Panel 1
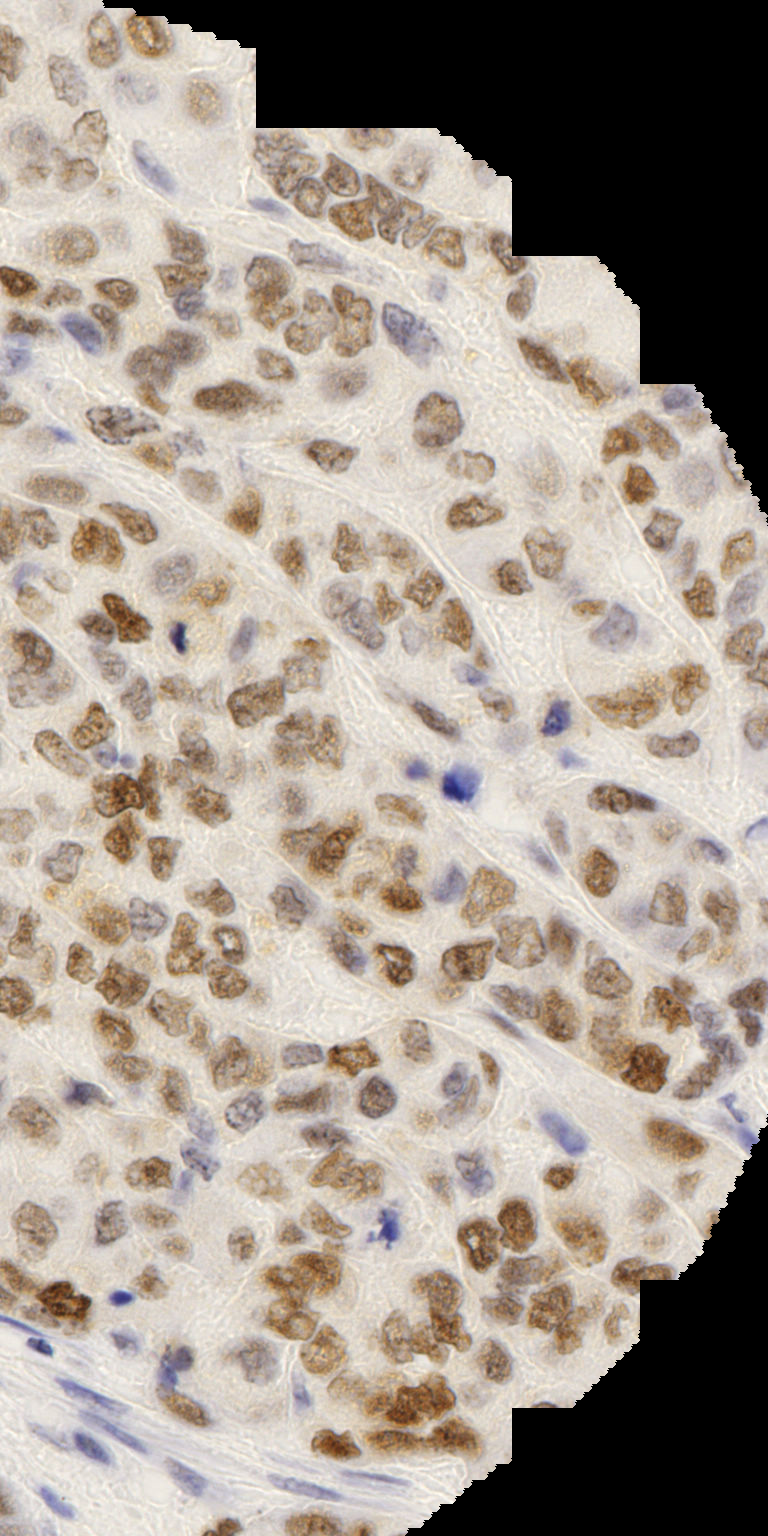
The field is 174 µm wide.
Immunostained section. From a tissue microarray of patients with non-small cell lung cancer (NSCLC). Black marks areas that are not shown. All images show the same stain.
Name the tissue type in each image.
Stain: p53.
Tumor.
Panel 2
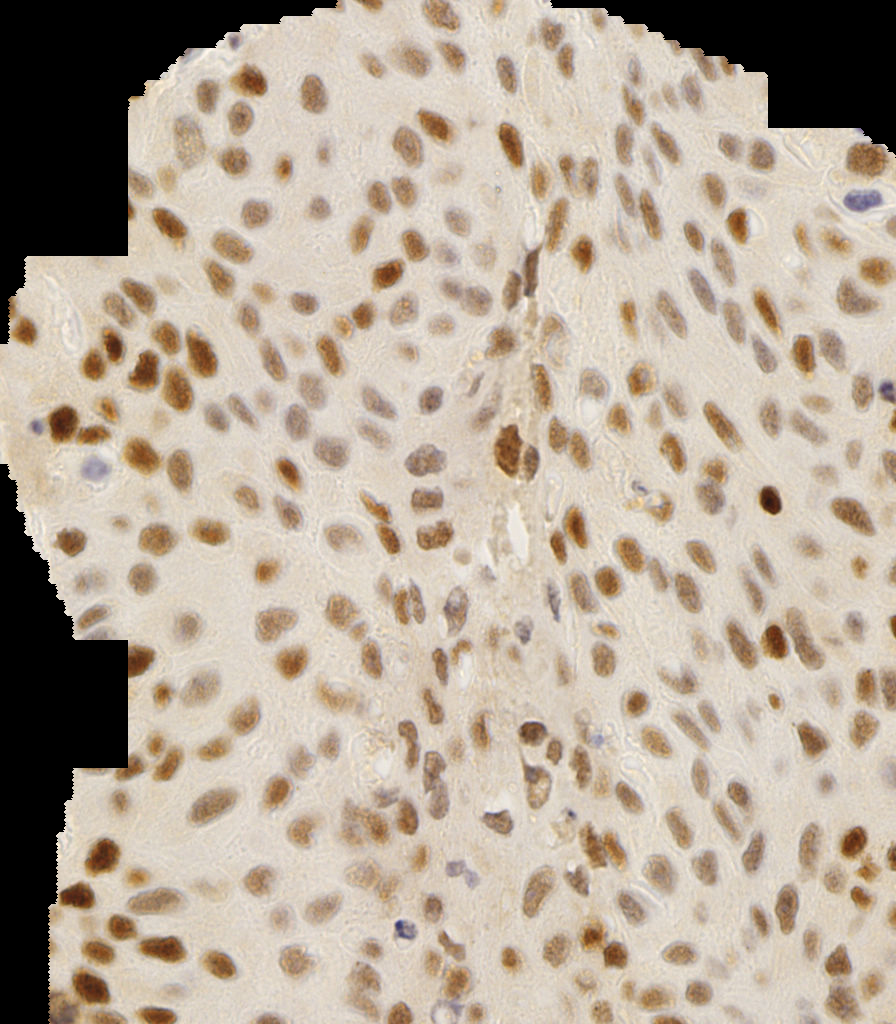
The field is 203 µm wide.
Tumor.
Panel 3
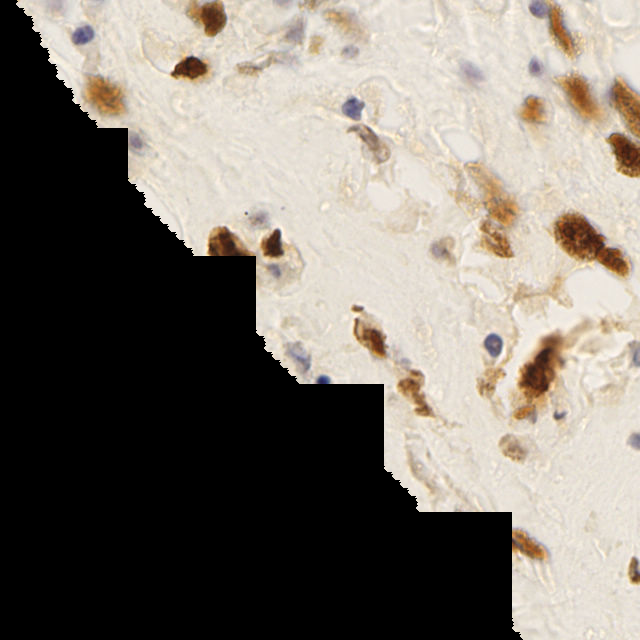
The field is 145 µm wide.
Stromal tissue.